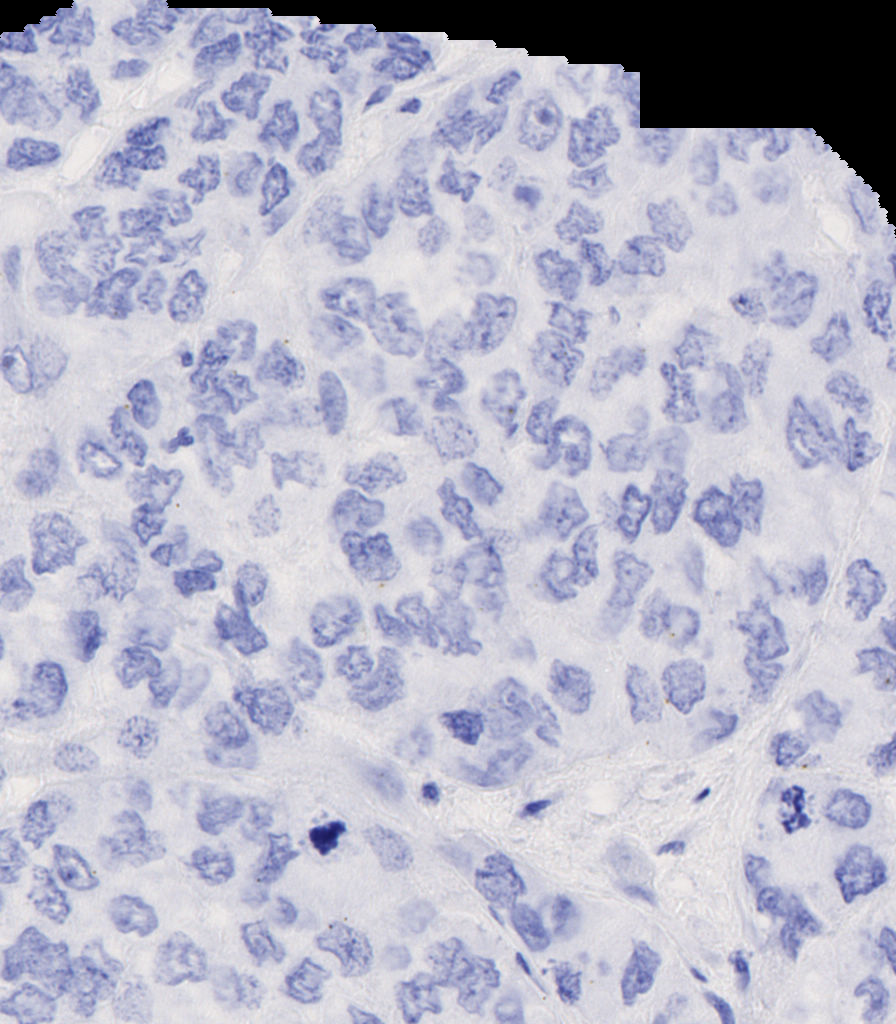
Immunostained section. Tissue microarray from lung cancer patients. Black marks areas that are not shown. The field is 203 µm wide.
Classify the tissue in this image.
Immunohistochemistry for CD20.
Tumor cells.